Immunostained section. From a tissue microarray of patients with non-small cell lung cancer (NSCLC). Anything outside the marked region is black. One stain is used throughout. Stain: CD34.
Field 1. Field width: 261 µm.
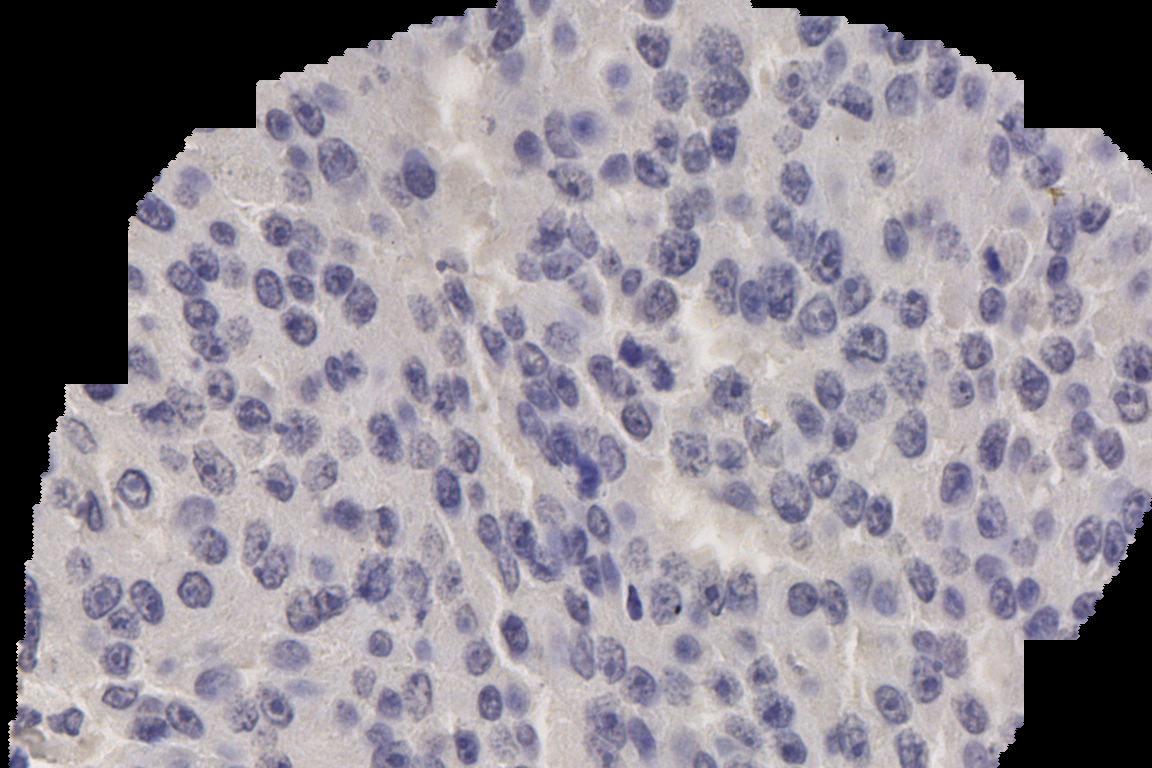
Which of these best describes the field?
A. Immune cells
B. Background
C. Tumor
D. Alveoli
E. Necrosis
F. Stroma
C. Tumor
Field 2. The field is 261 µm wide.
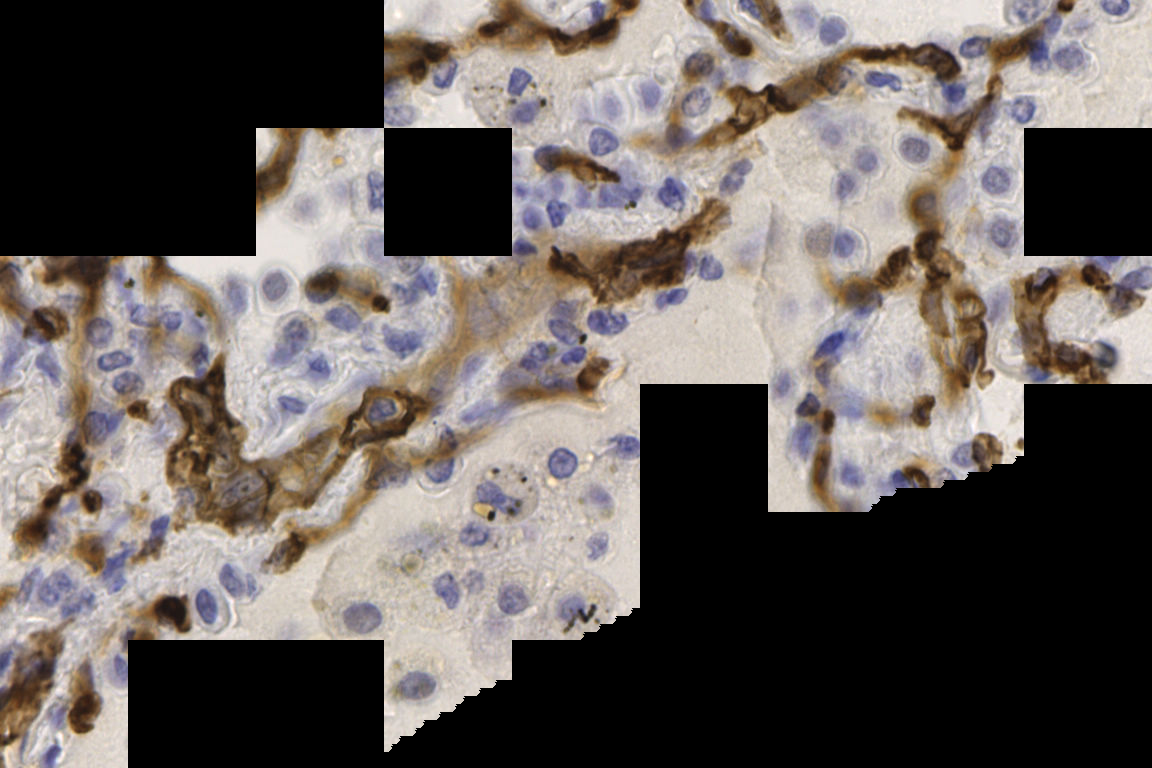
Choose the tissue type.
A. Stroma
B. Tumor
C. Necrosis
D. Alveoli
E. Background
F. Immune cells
D. Alveoli